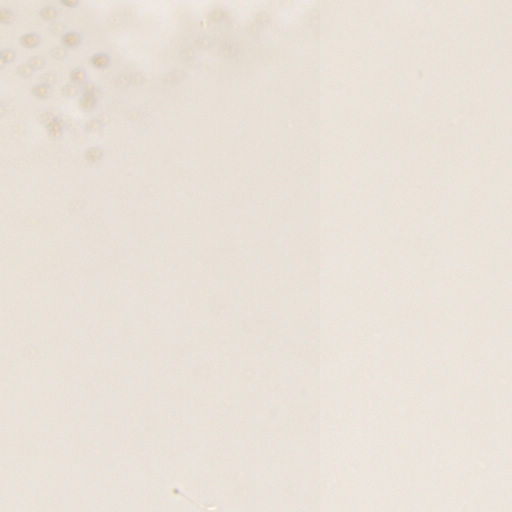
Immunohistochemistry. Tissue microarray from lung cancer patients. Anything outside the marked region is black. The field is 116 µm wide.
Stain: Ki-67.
{"tissue": "background"}